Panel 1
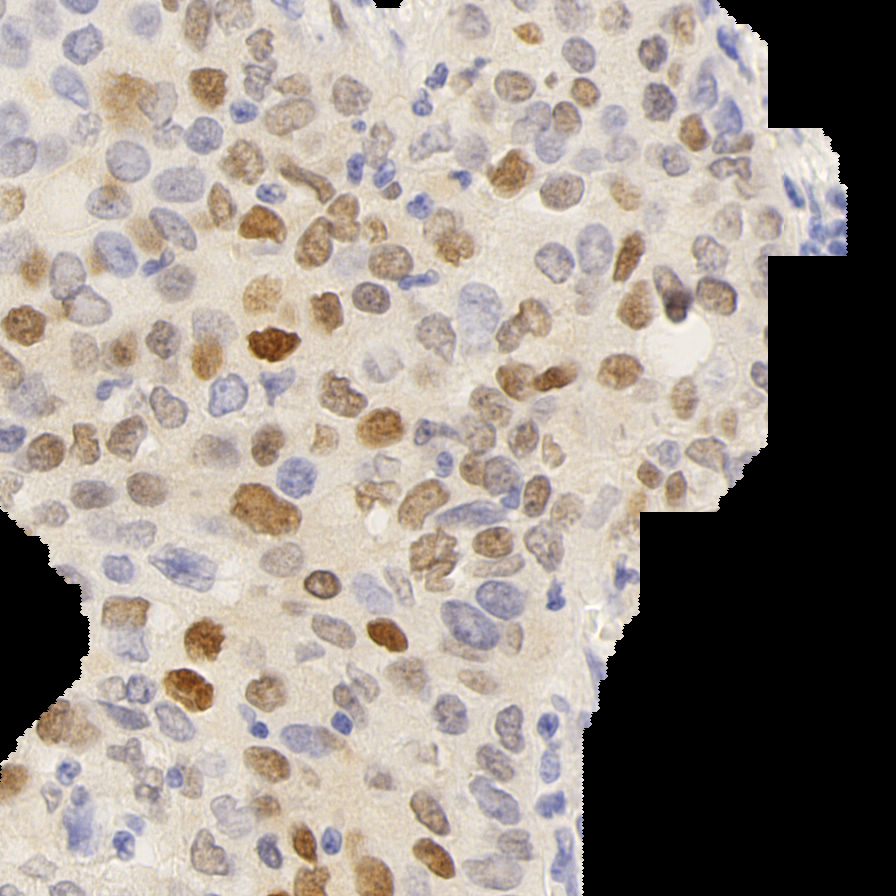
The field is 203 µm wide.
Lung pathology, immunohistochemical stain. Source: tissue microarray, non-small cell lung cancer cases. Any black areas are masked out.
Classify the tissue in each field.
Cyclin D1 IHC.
Tumor.
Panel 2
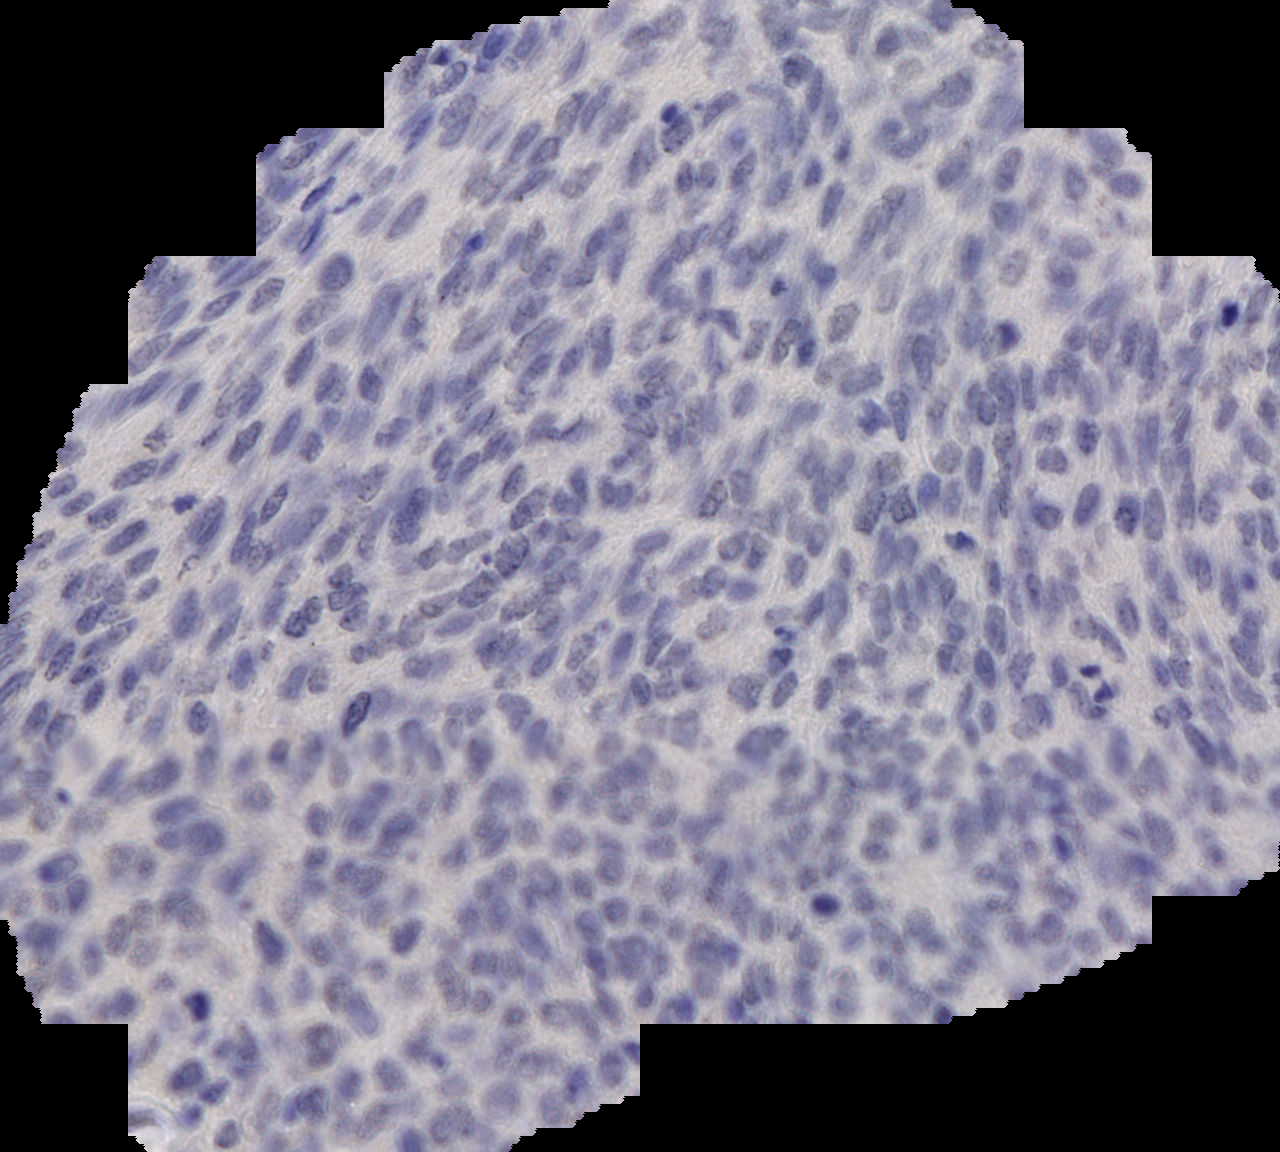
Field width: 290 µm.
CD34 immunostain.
Tumor.
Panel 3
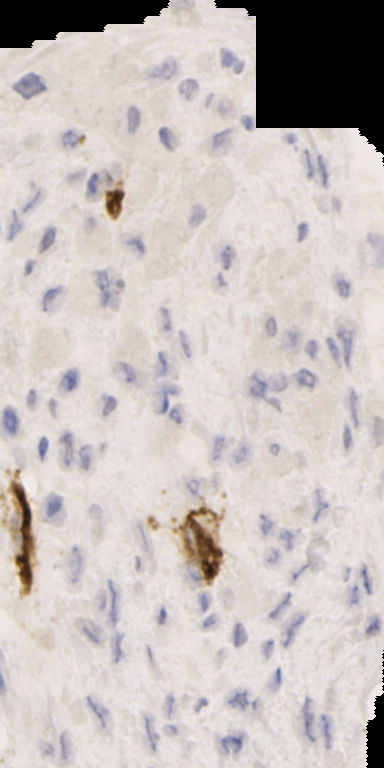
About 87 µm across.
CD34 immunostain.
Stromal tissue.